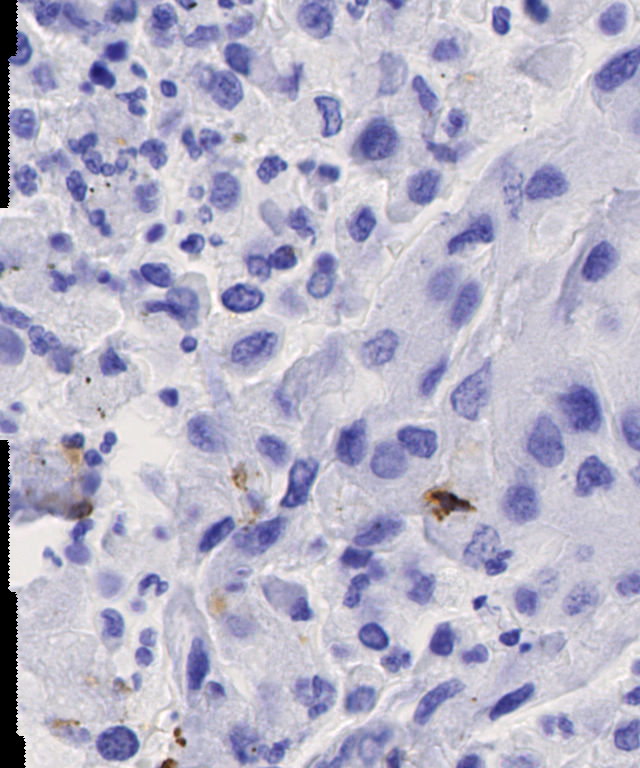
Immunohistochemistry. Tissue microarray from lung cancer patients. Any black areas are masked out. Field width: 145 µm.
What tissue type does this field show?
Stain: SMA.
Tumor tissue.